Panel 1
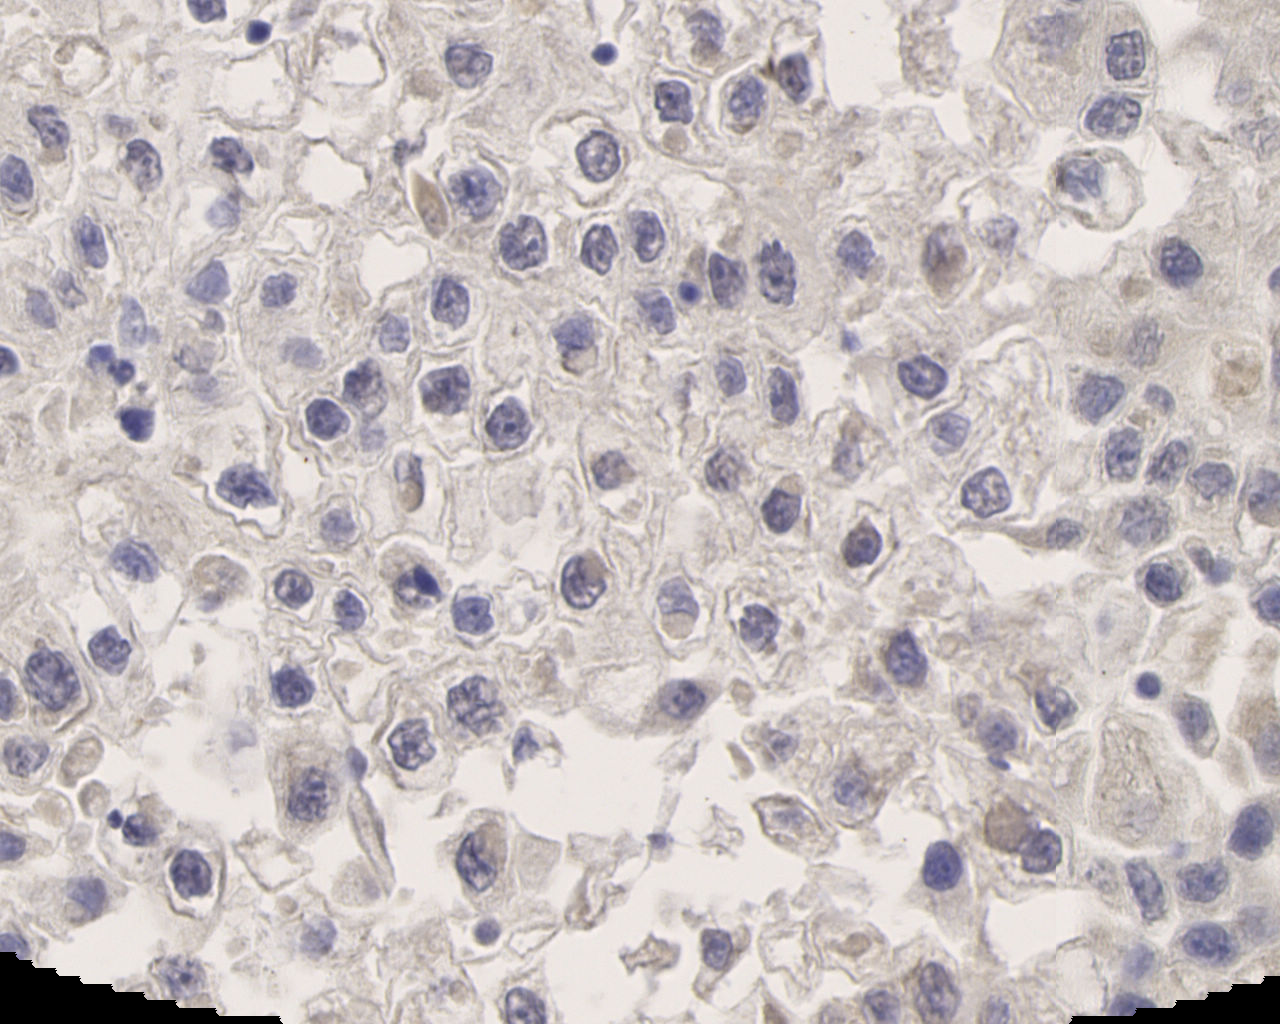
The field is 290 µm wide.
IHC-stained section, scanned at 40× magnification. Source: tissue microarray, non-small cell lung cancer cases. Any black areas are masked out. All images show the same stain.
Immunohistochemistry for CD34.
Tumor tissue.
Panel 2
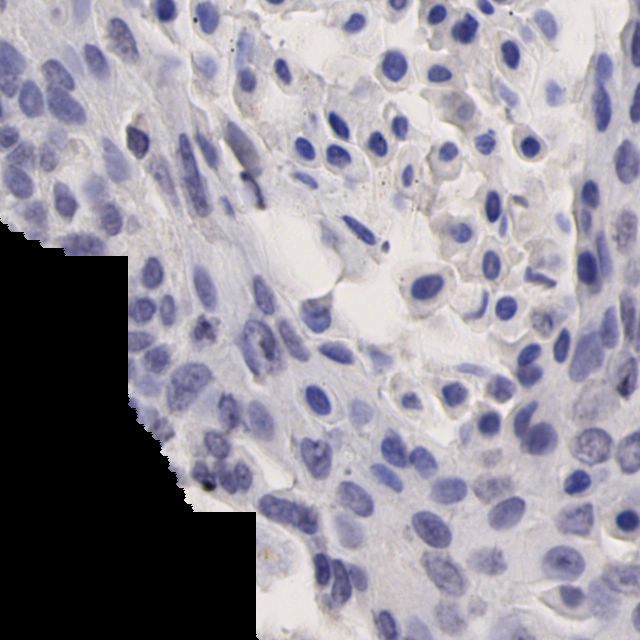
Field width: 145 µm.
Tissue type: tumor tissue.
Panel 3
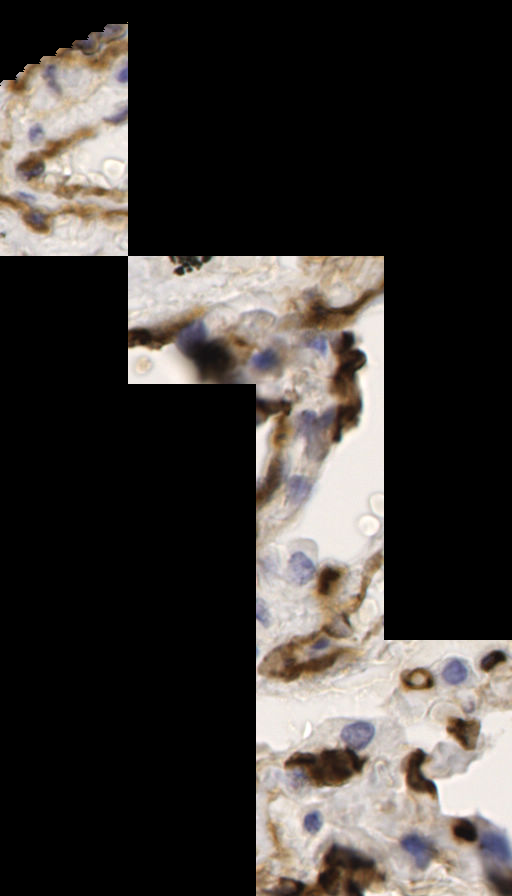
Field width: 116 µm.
Alveoli.